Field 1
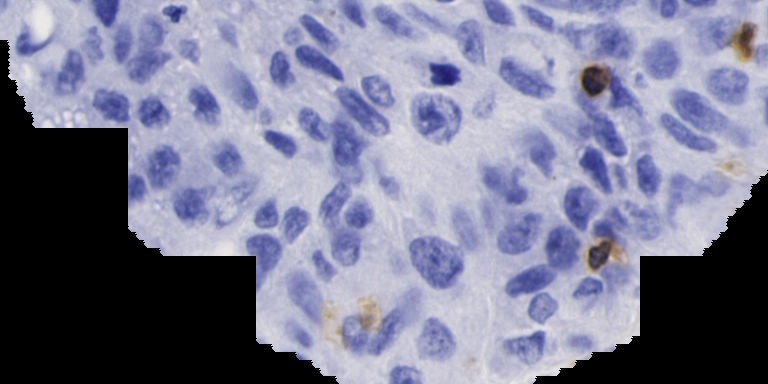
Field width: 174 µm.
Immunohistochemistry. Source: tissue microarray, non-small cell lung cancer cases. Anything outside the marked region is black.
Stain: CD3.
The field consists mainly of tumor.
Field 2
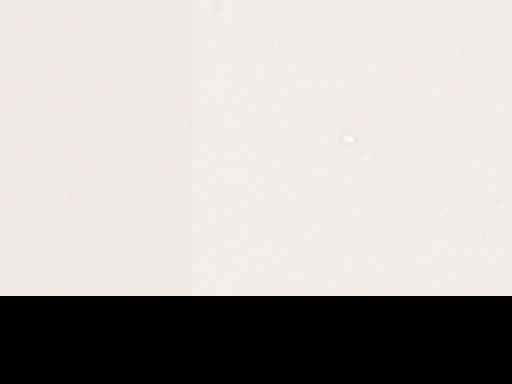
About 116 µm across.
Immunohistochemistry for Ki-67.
Background.